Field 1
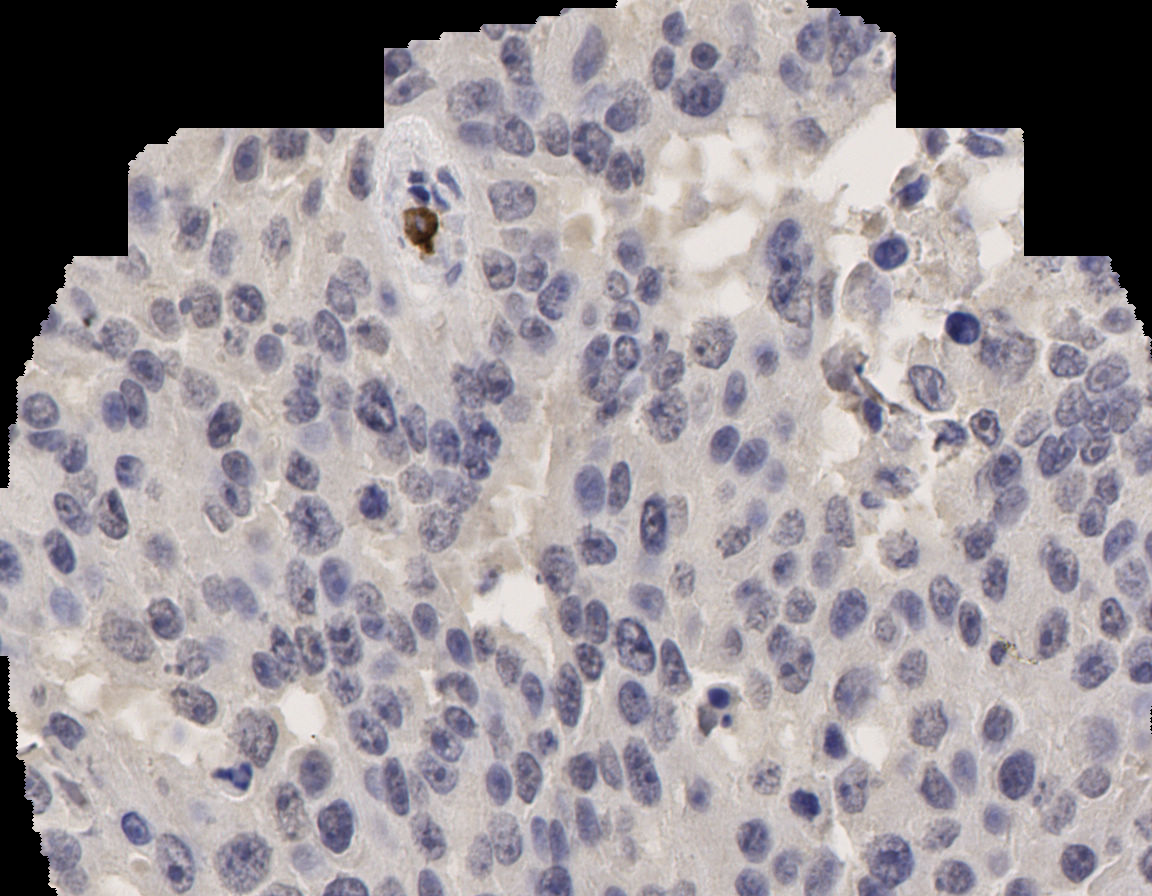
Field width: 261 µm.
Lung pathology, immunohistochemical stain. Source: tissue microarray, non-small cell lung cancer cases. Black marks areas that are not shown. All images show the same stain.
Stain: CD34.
The region was marked as tumor.
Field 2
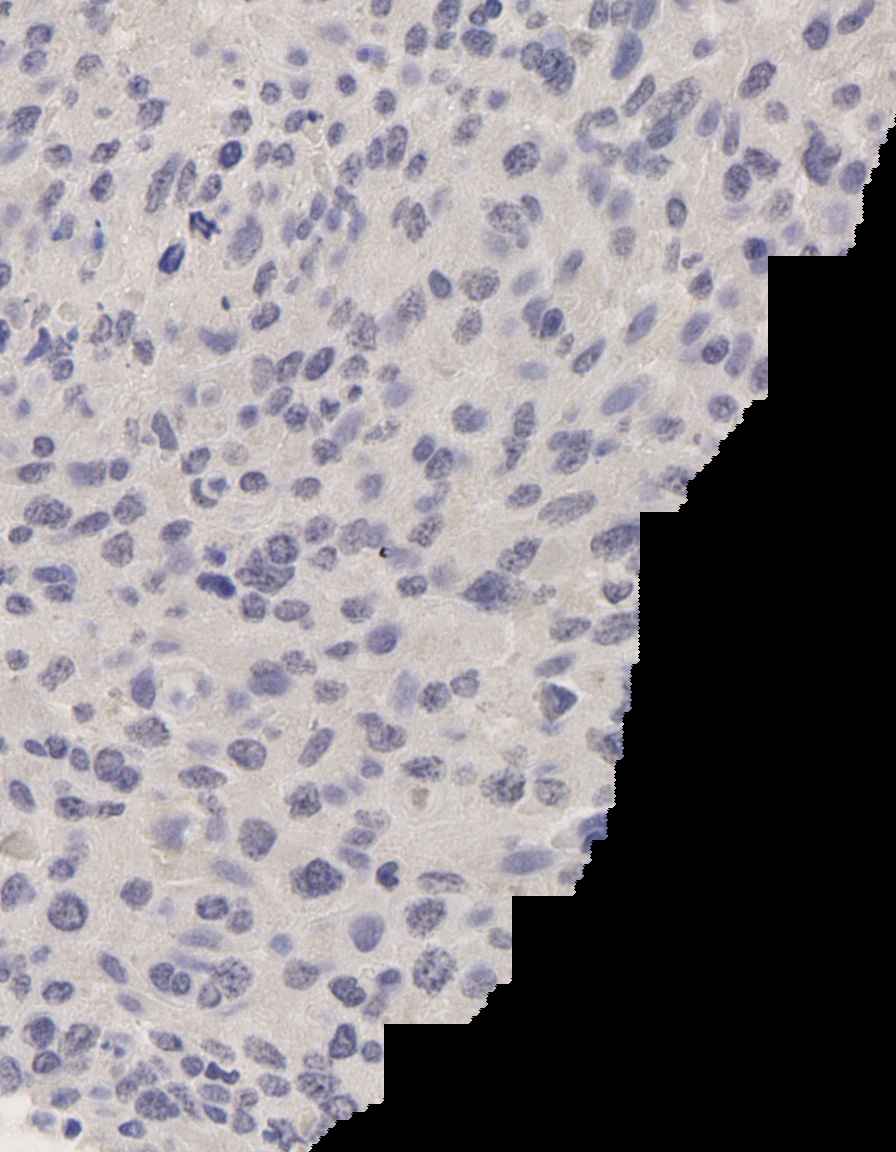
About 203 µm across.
The field consists mainly of tumor.
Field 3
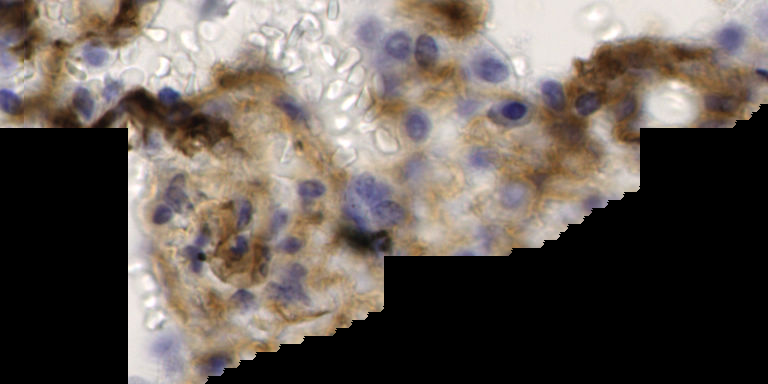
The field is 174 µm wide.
The field consists mainly of alveolar tissue.